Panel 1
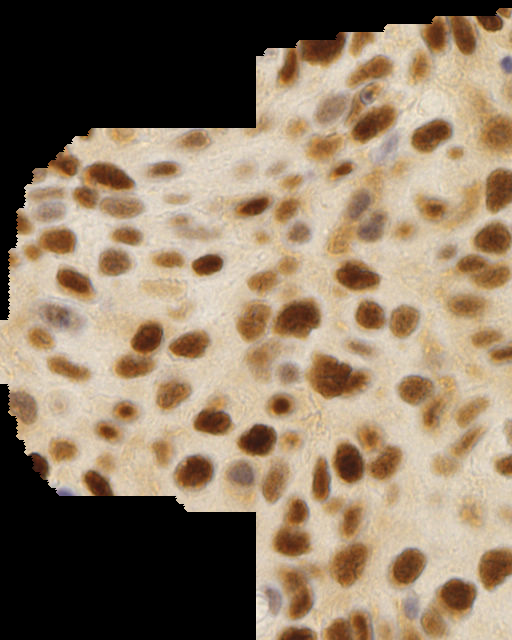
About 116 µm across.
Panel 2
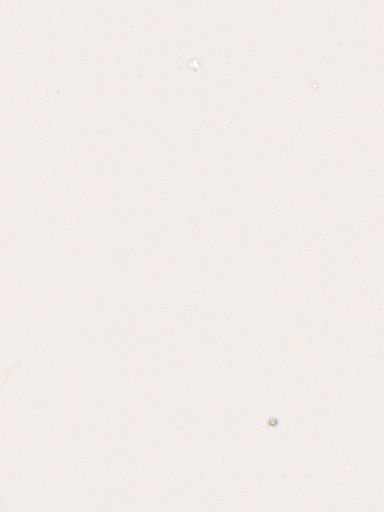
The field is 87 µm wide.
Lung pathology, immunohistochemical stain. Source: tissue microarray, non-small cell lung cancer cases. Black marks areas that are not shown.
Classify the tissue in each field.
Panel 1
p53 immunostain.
Tumor cells.
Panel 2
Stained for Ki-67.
Background.